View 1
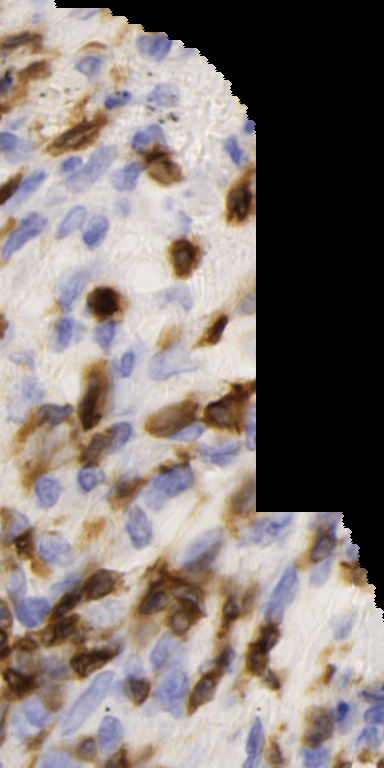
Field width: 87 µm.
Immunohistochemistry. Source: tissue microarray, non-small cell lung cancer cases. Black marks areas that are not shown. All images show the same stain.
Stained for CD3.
The field consists mainly of immune cells.
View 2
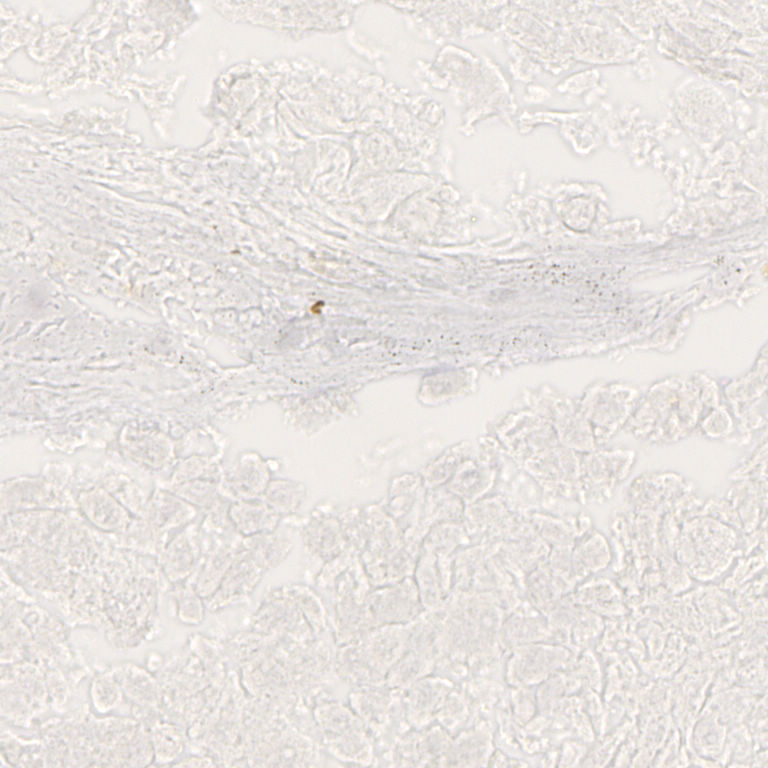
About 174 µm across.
This field shows necrosis.
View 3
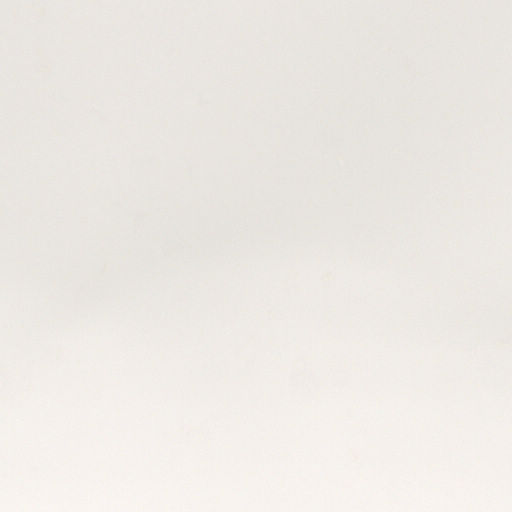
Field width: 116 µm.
Labeled "background".